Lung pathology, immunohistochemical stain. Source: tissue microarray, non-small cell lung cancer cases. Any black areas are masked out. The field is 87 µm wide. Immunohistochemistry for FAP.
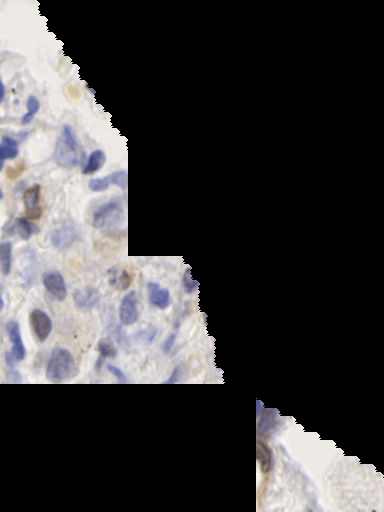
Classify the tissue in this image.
Alveoli.